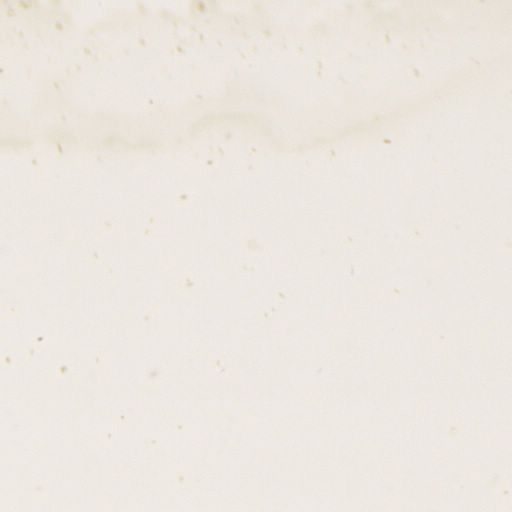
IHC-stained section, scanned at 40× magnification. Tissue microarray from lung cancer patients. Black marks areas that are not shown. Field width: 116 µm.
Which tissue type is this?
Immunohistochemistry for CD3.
Background.